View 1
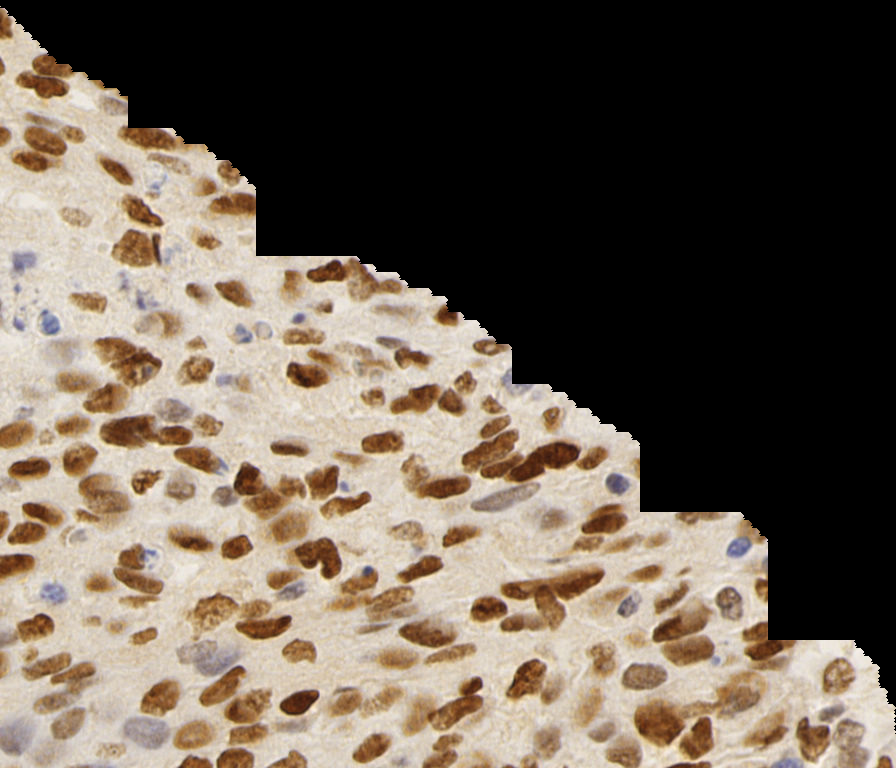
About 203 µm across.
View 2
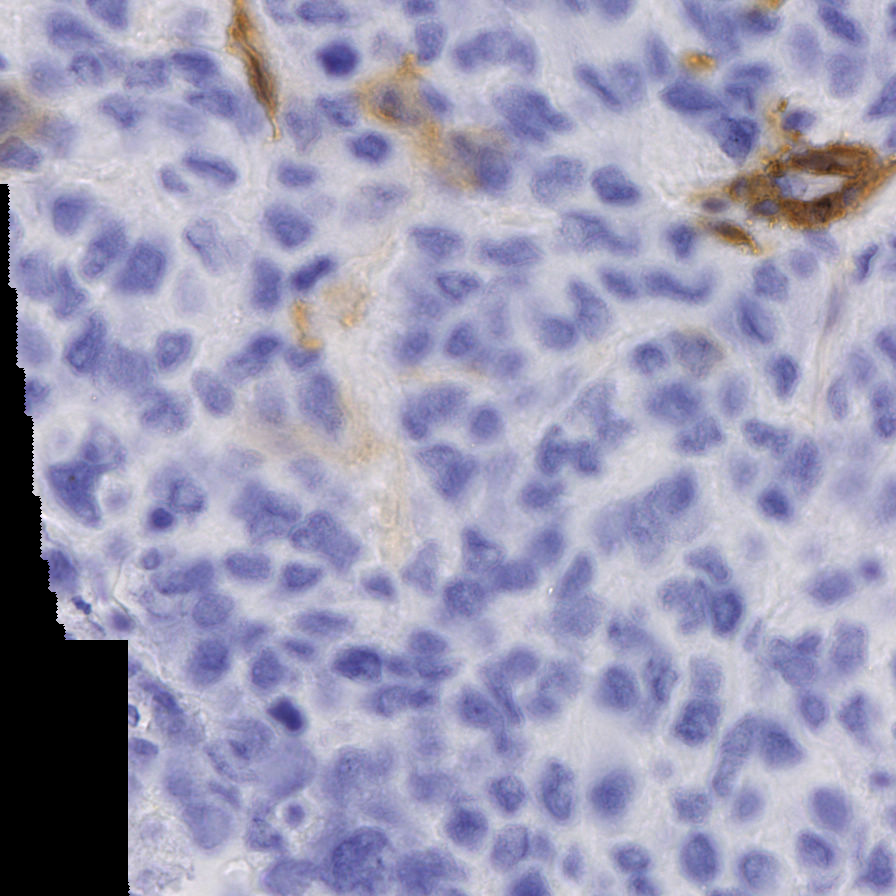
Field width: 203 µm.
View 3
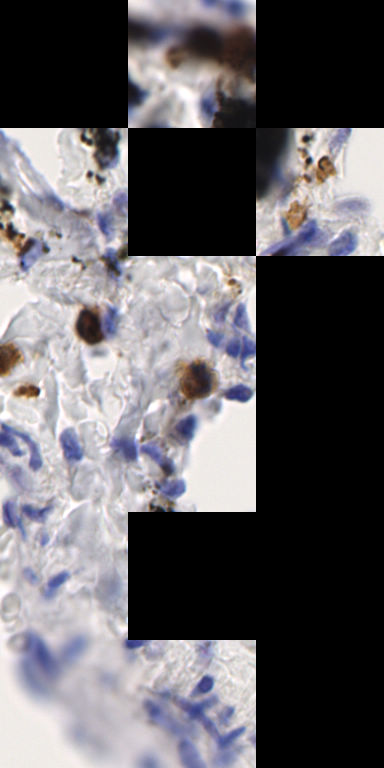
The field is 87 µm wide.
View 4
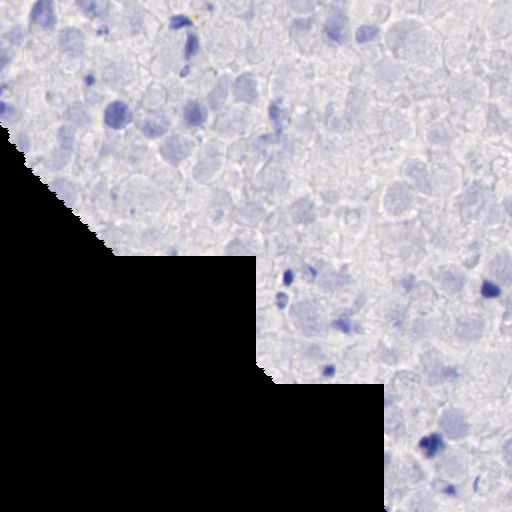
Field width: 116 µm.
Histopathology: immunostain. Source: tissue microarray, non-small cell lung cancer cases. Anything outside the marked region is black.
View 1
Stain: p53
Tissue: tumor
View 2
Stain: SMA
Tissue: tumor
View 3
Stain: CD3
Tissue: alveoli
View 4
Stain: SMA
Tissue: necrosis